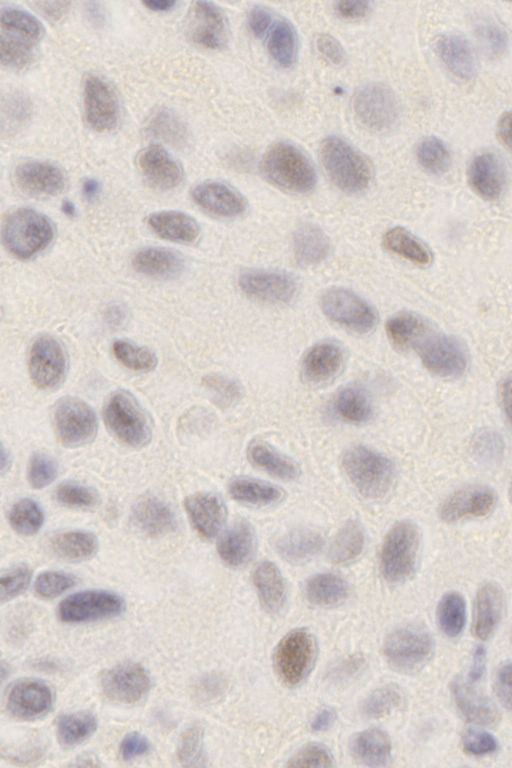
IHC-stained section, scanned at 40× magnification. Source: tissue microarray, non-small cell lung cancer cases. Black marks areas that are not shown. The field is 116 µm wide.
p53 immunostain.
Predominantly tumor.